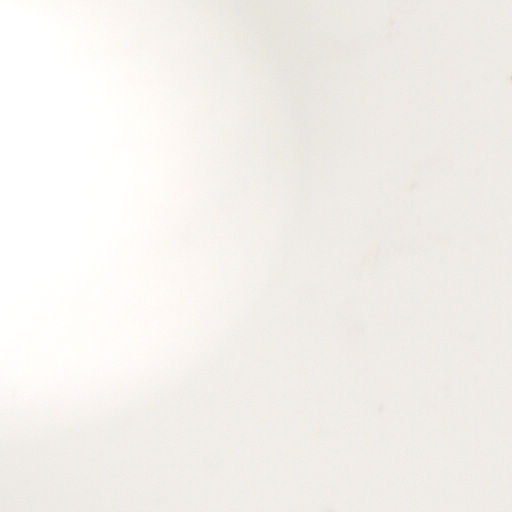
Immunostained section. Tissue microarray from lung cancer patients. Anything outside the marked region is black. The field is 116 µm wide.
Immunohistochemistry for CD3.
{"tissue": "background"}